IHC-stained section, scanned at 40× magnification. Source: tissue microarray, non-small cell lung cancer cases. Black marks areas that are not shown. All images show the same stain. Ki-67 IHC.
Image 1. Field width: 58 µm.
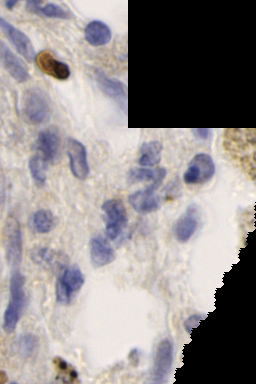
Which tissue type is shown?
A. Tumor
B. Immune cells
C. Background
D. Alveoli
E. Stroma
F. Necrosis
D. Alveoli
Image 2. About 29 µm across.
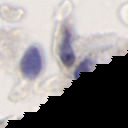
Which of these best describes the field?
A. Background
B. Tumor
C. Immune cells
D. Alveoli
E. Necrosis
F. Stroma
D. Alveoli